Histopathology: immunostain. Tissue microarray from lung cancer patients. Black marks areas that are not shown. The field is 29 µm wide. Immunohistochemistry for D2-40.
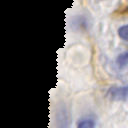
Tissue: alveoli